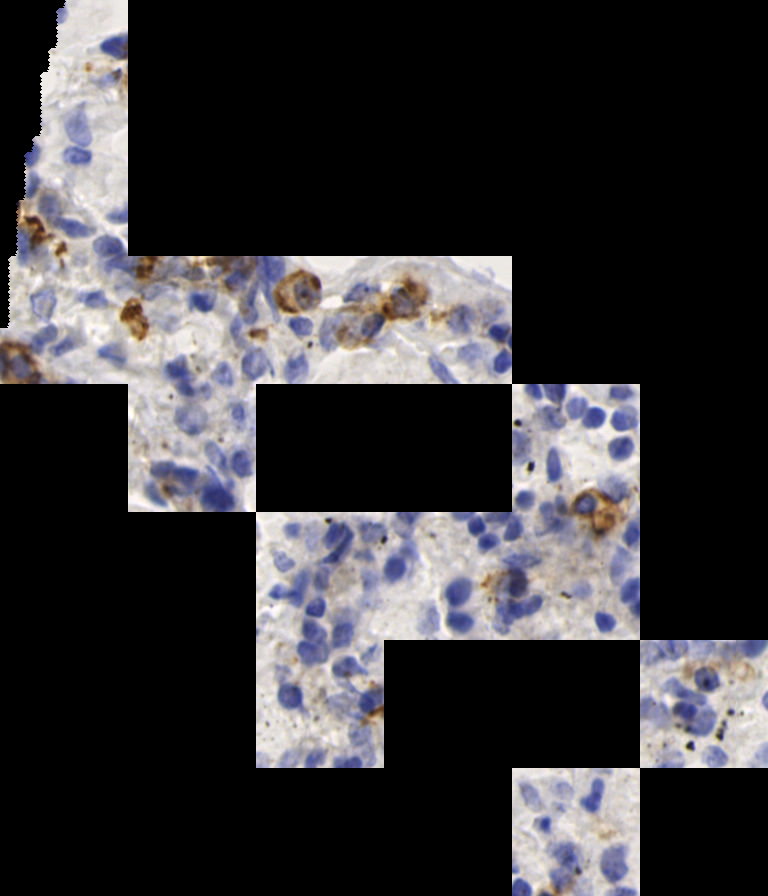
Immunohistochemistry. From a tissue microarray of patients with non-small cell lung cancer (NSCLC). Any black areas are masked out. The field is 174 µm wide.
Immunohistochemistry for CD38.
Predominantly alveolar tissue.